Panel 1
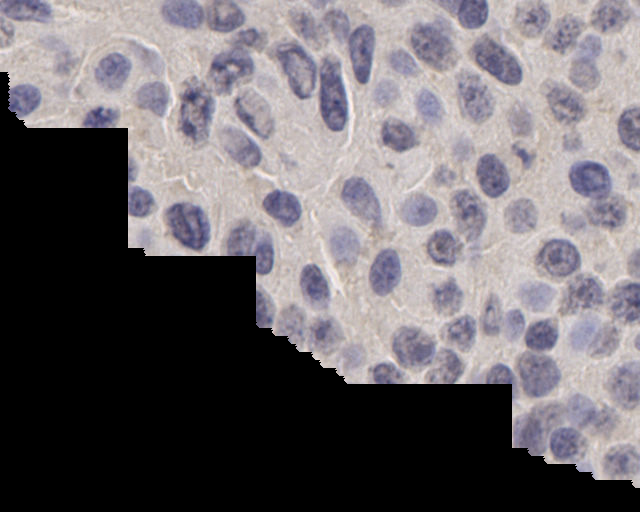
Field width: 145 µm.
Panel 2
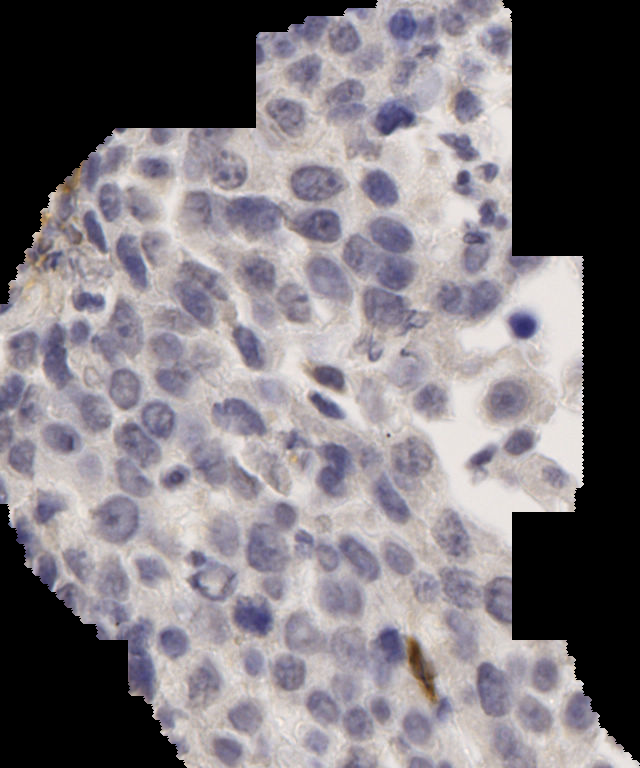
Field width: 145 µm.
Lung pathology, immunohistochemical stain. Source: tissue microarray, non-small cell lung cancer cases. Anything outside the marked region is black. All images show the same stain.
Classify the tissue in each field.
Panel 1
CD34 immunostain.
Tumor cells.
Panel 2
Tumor cells.